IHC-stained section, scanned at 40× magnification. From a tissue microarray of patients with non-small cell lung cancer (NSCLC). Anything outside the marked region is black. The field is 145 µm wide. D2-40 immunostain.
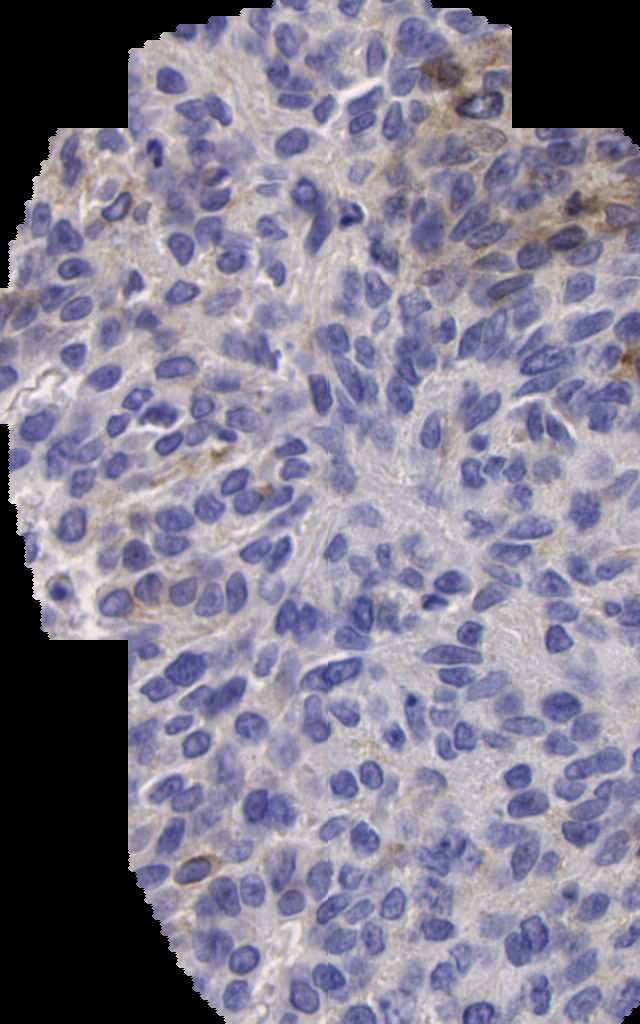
The field consists mainly of tumor.